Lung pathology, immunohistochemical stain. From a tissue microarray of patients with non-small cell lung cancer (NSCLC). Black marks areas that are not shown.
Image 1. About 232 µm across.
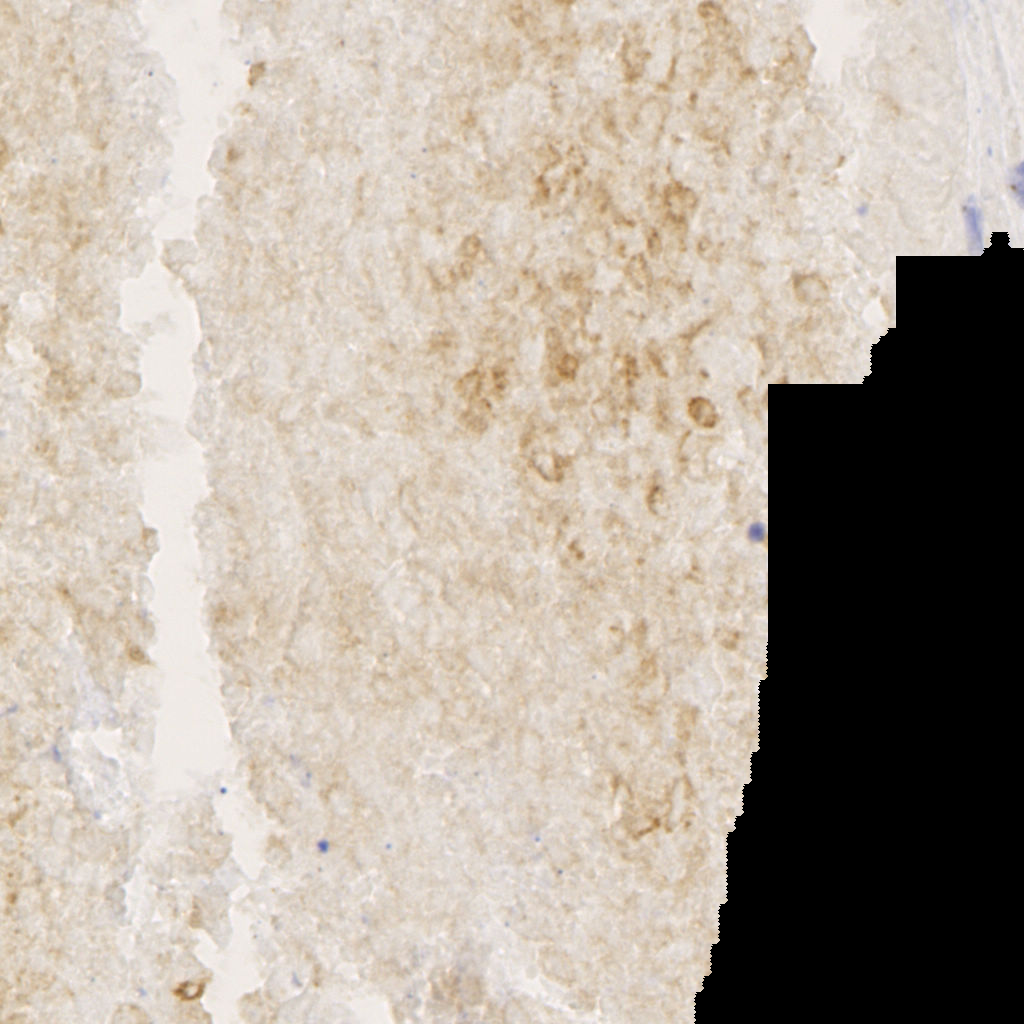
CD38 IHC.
Necrotic tissue.
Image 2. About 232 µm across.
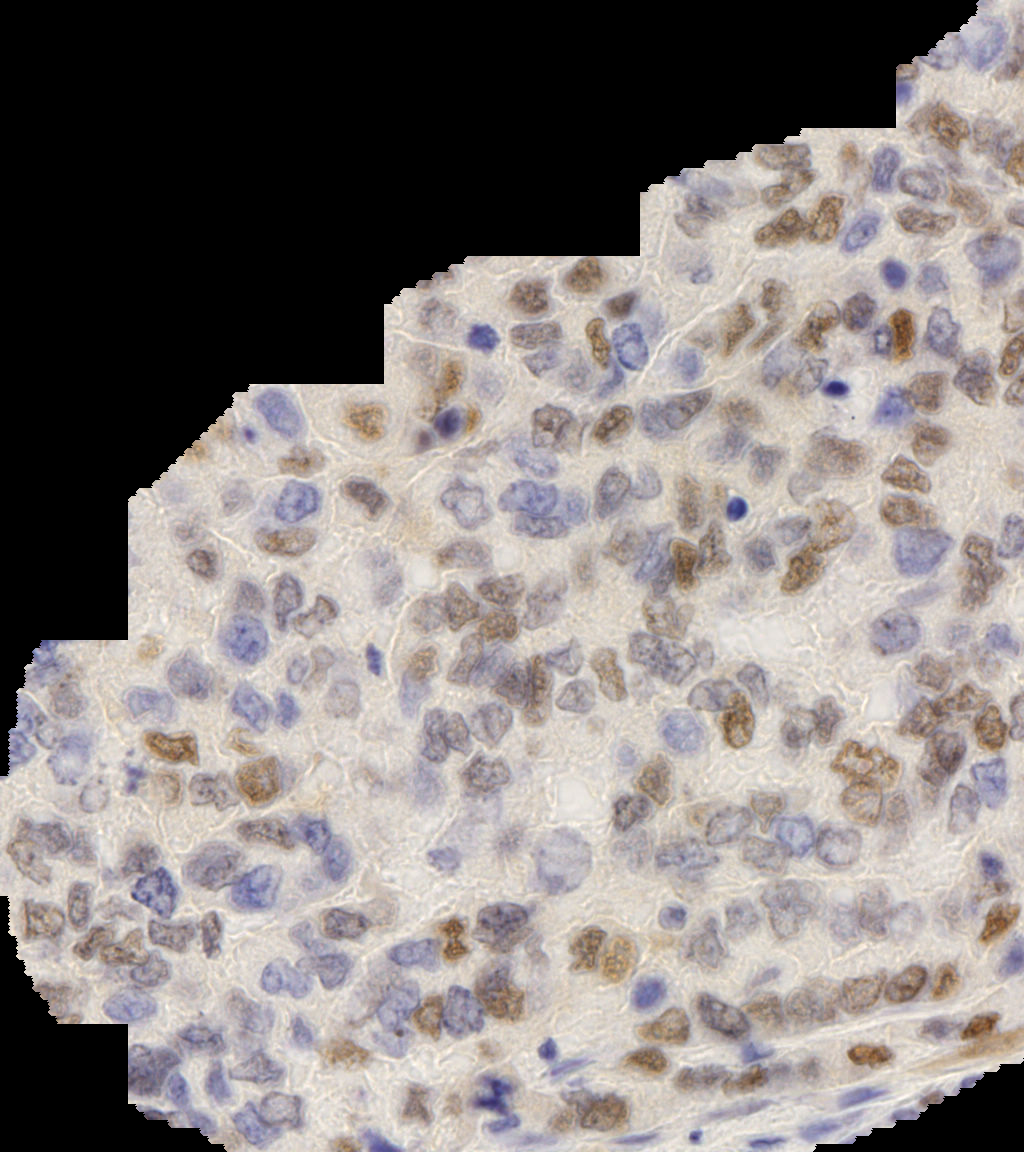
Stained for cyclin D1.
Tissue type: tumor.